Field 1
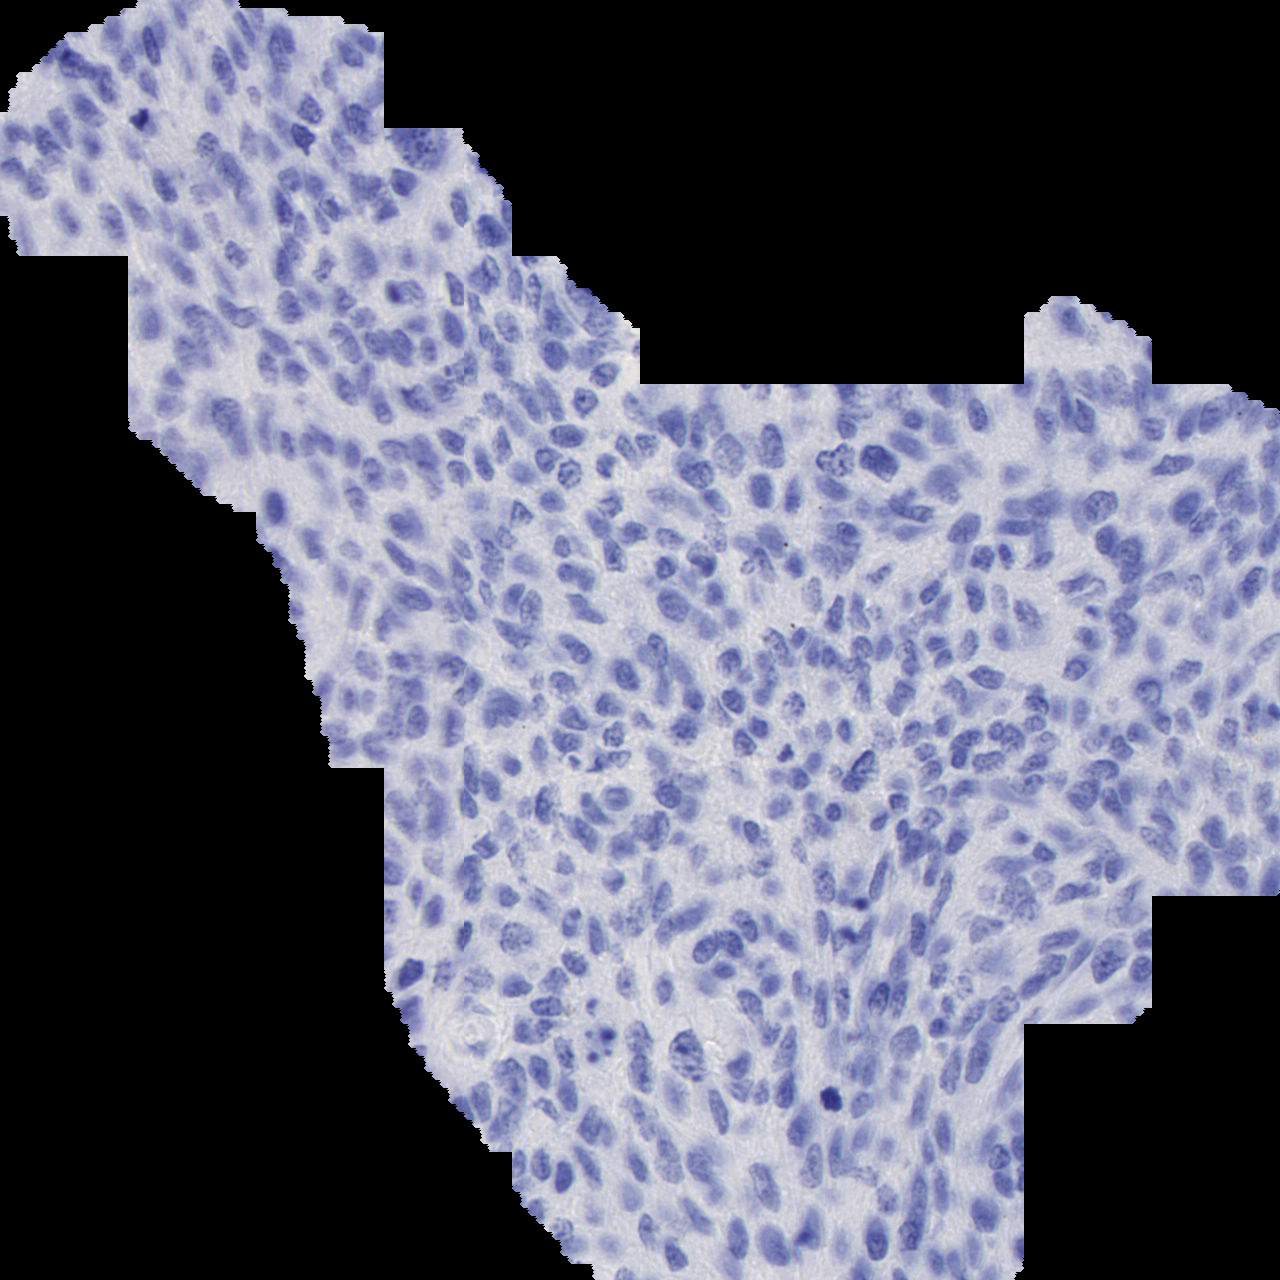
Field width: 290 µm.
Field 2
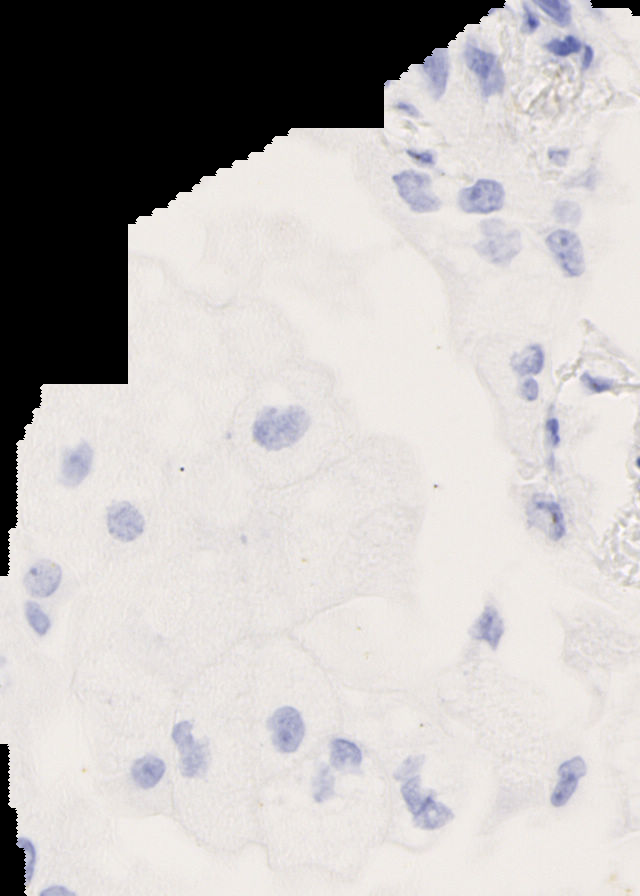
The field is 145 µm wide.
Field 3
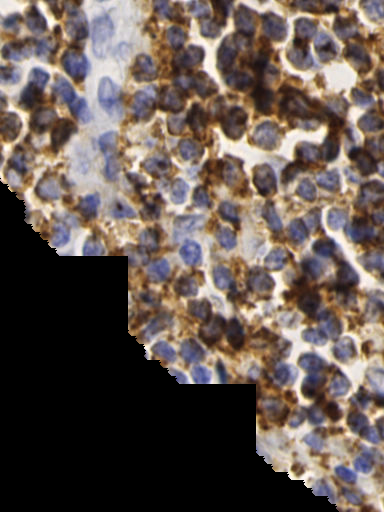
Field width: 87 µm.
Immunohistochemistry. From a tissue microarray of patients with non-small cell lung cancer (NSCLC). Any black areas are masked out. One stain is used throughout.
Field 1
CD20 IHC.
The field consists mainly of tumor tissue.
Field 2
The field consists mainly of tumor tissue.
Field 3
Immune cells.